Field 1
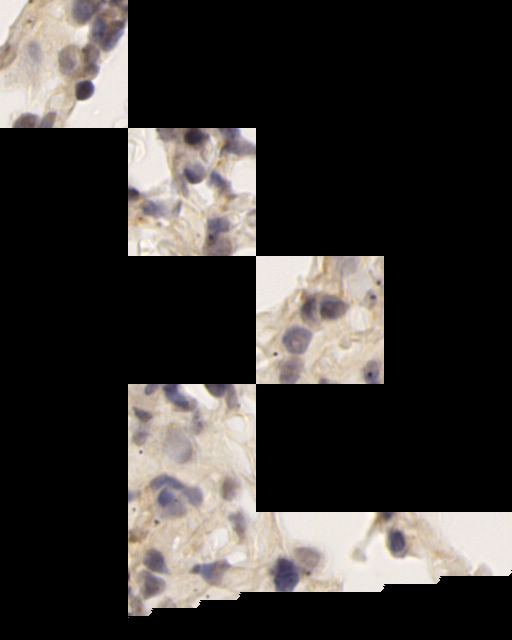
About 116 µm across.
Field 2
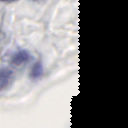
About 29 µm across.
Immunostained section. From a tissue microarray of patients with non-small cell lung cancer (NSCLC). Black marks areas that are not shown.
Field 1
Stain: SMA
Tissue: alveoli
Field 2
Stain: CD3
Tissue: alveoli